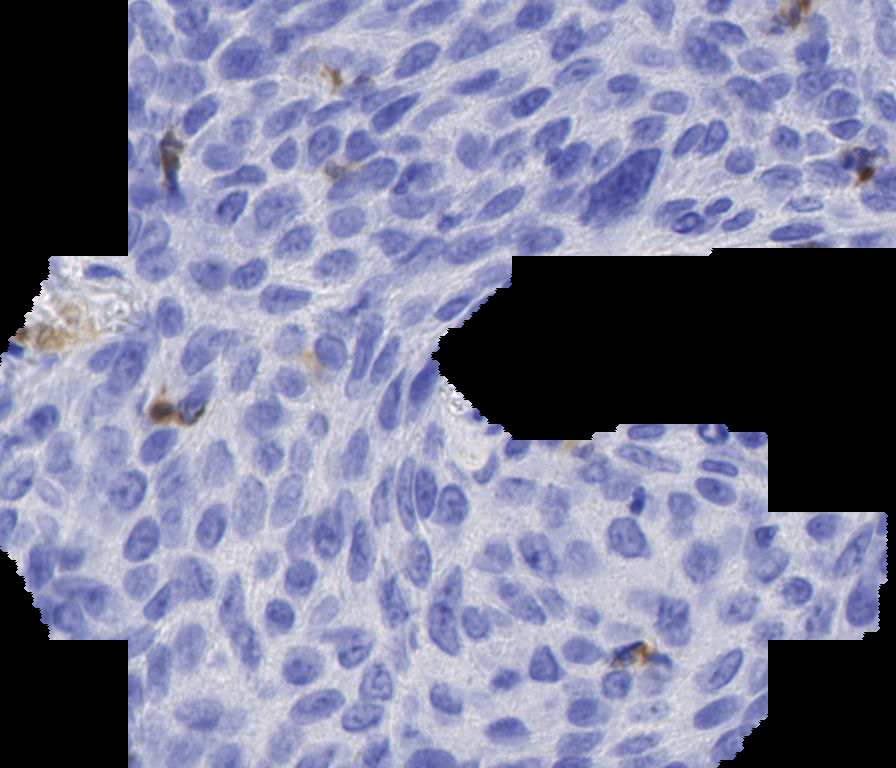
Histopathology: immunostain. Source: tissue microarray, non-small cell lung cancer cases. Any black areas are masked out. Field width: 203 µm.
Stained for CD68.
The field consists mainly of tumor cells.